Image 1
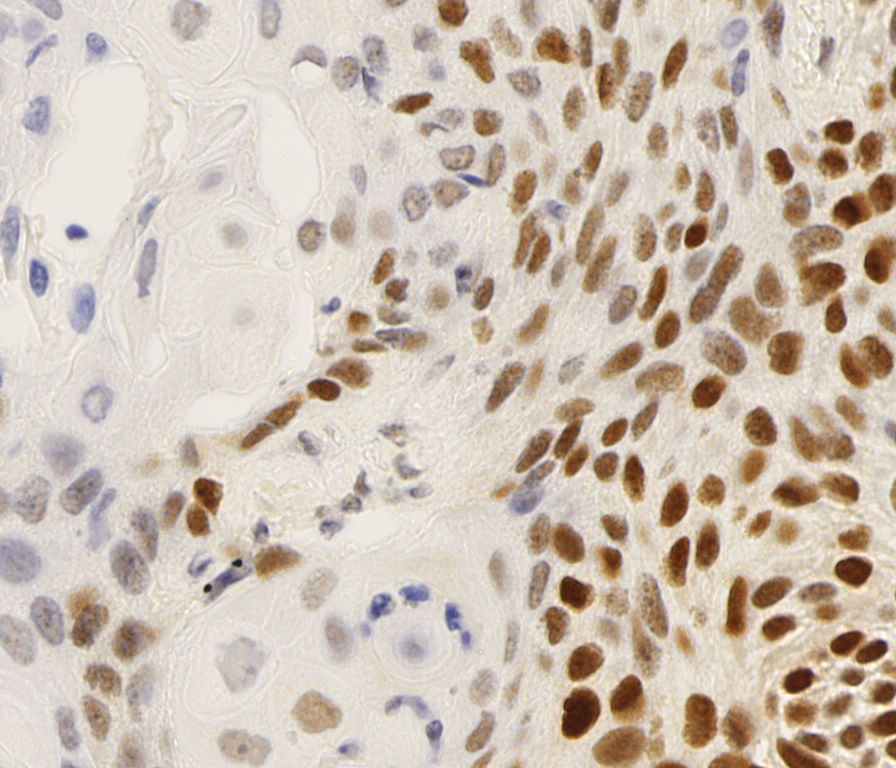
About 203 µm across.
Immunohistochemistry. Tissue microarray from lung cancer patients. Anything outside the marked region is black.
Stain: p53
Tissue: tumor
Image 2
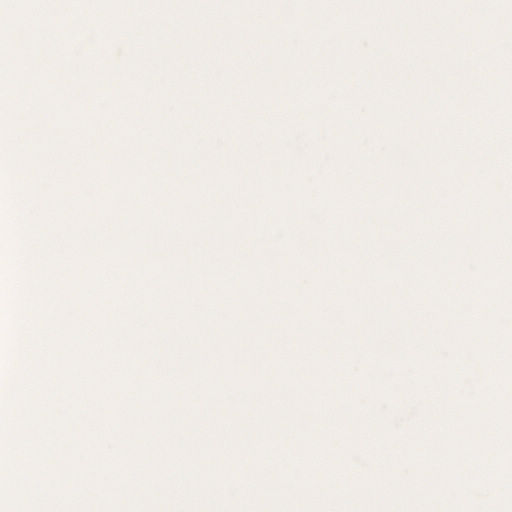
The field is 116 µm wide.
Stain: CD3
Tissue: background
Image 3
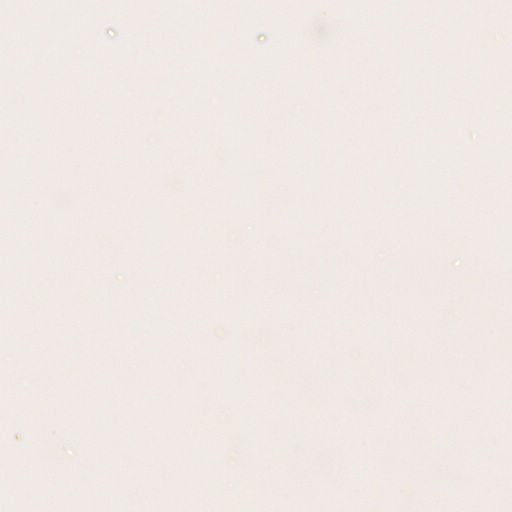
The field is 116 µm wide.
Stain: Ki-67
Tissue: background